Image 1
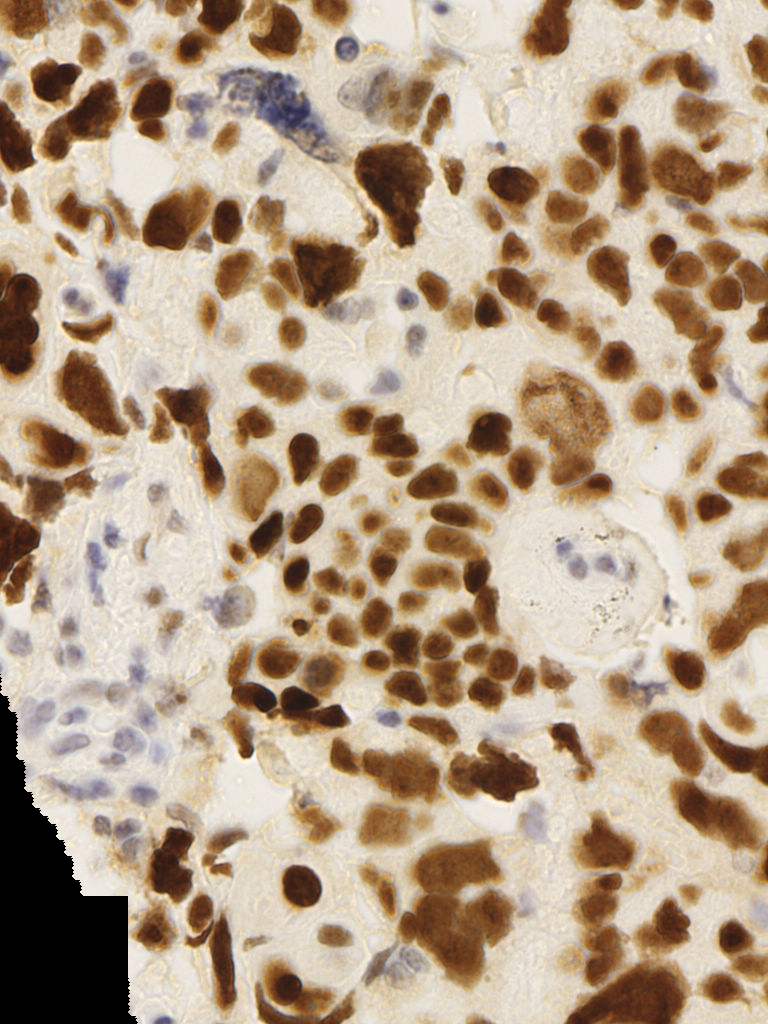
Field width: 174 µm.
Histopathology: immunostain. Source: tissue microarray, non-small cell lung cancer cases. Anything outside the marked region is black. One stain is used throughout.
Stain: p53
Tissue: tumor
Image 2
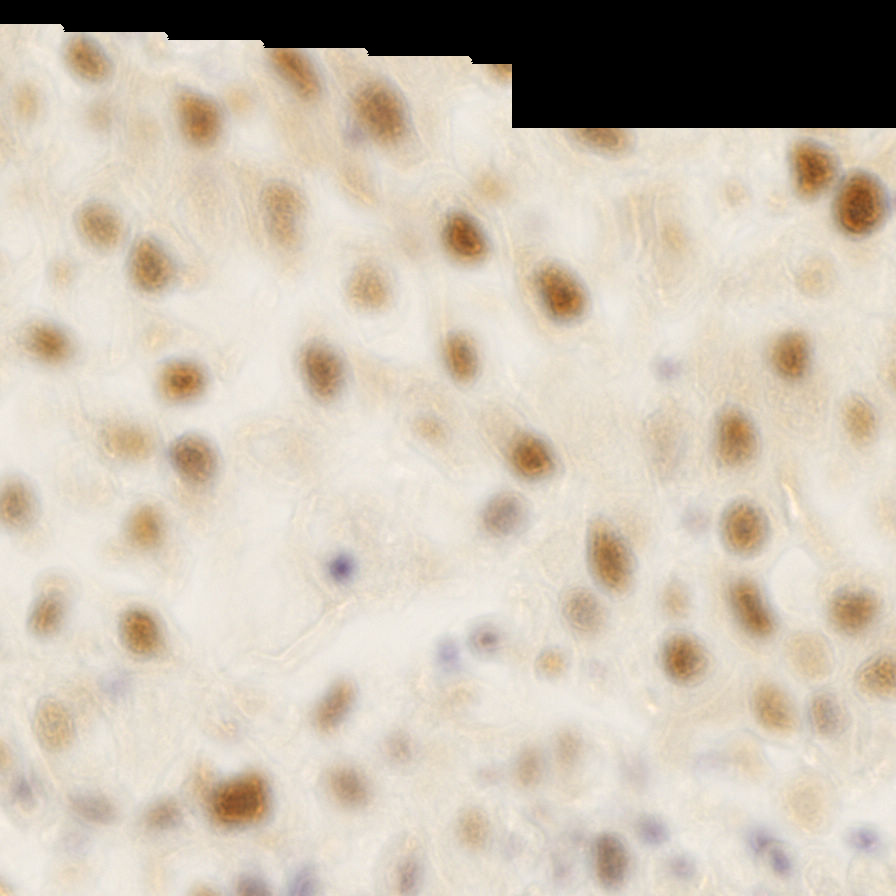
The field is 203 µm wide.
Tissue: tumor
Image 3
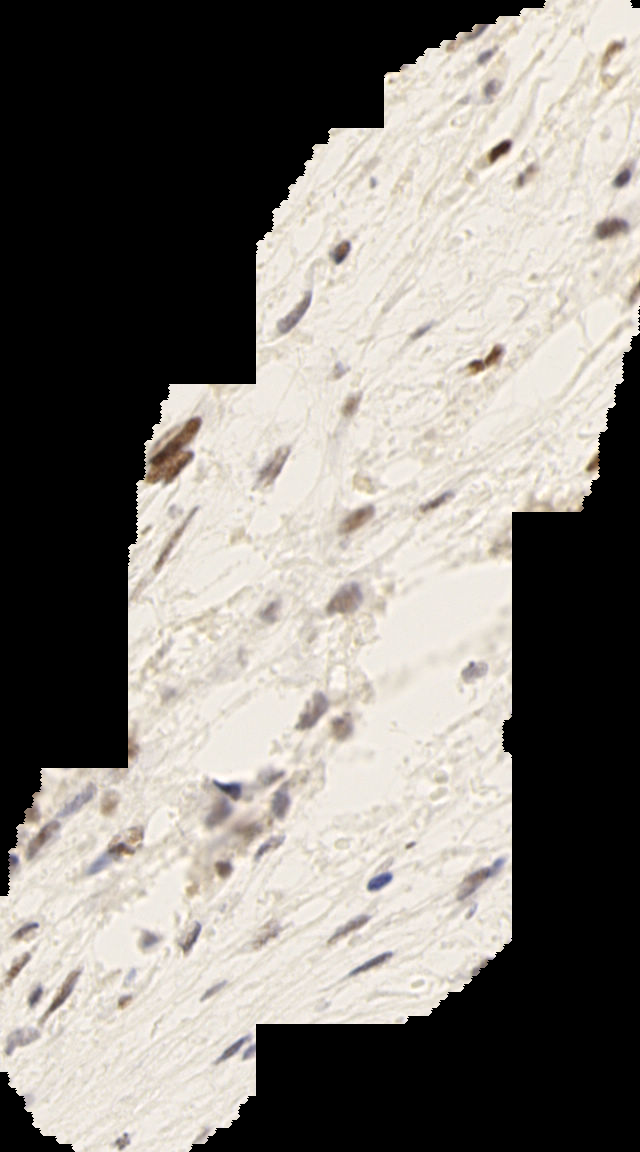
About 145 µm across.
Tissue: stroma